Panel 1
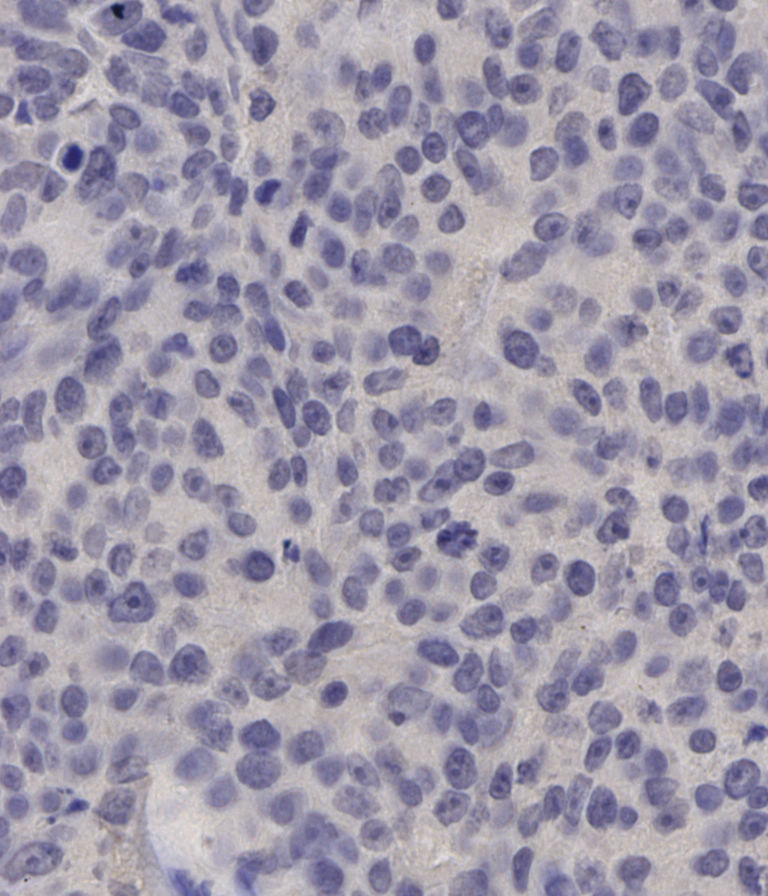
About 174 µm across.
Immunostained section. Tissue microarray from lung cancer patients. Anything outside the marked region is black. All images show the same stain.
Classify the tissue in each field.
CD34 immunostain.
Tumor cells.
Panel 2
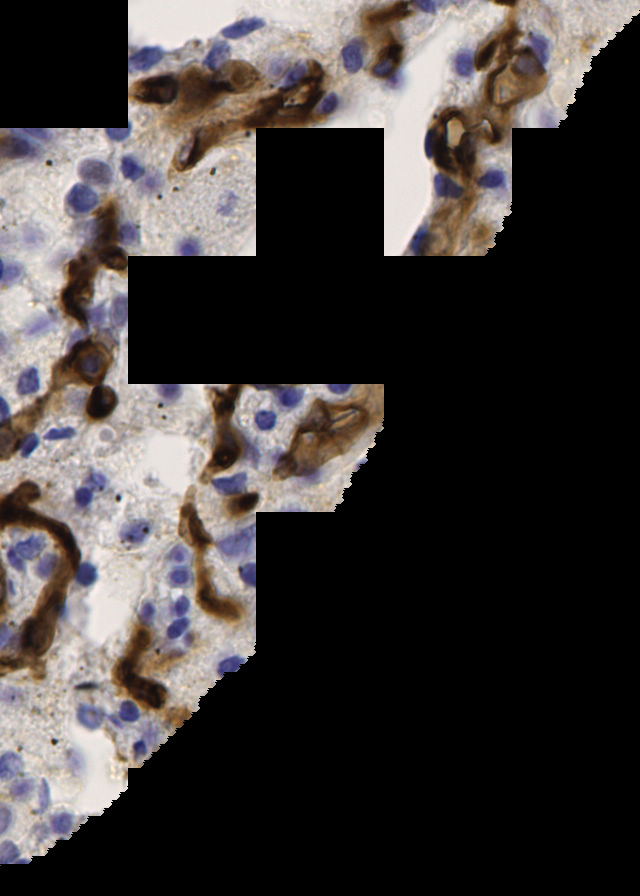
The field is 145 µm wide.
Alveolar tissue.
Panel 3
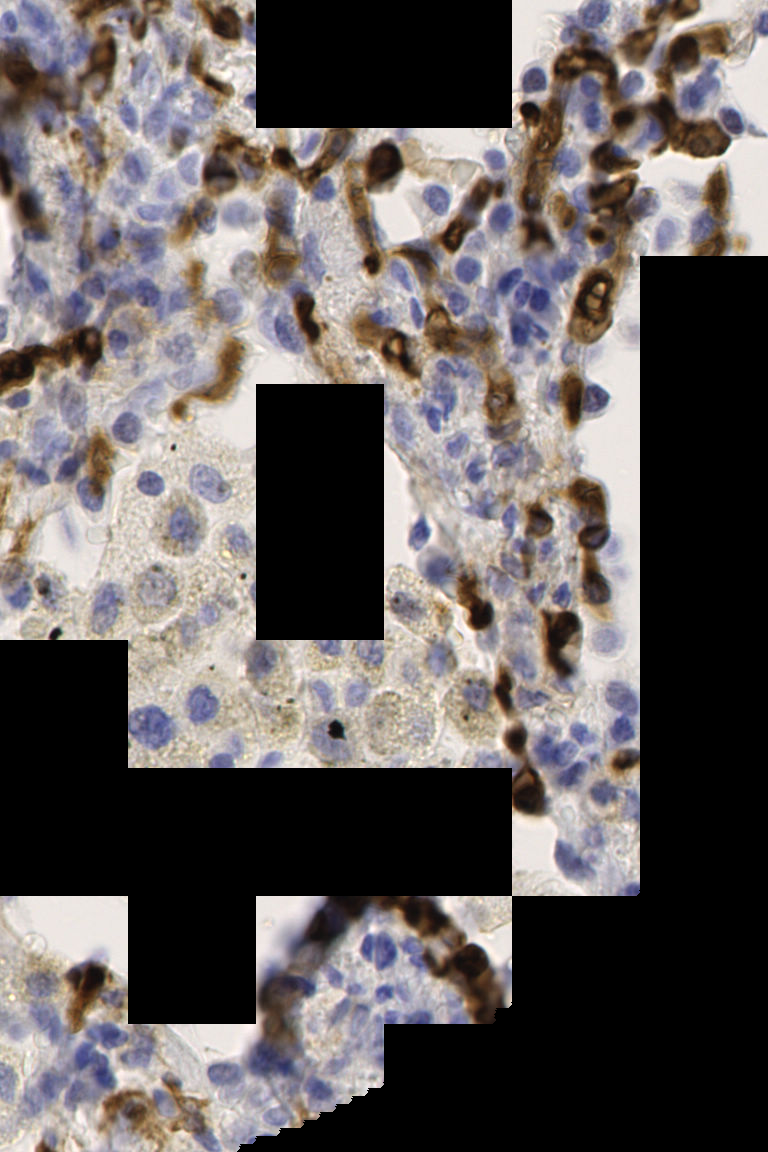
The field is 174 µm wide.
Alveolar tissue.
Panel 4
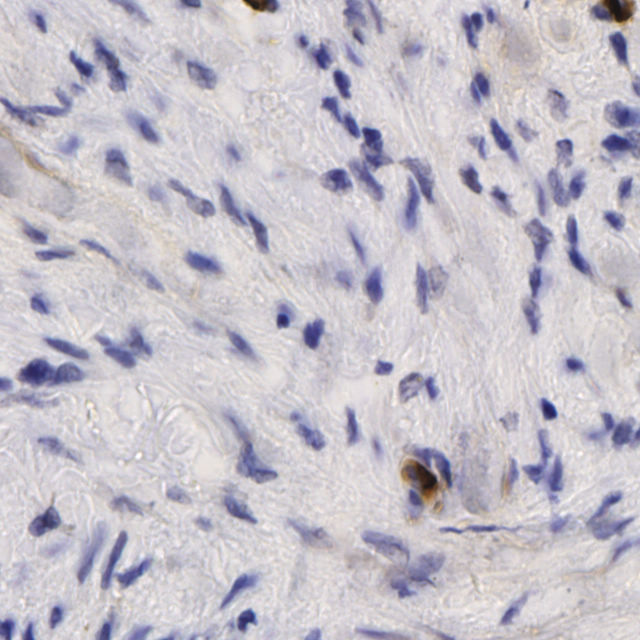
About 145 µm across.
Stroma.